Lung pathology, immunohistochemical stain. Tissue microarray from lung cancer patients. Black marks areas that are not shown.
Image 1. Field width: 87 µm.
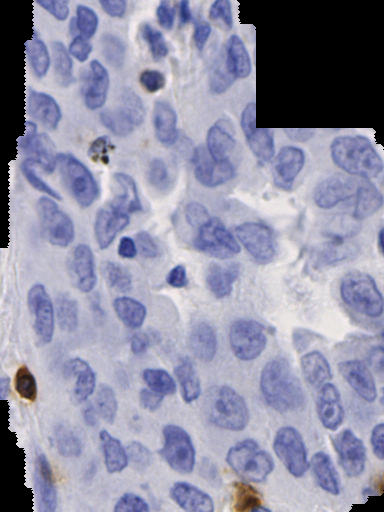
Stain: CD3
Tissue: tumor
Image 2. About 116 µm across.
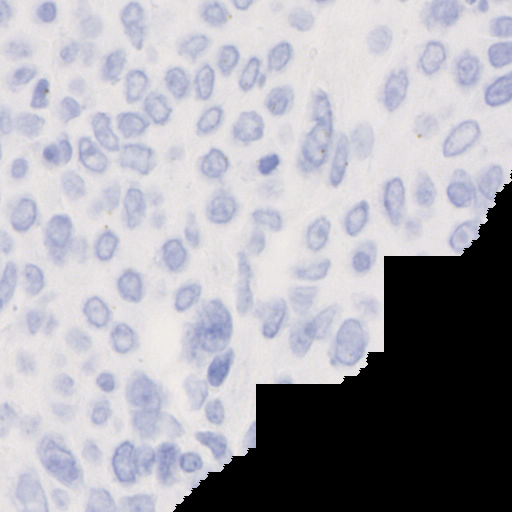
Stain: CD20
Tissue: tumor